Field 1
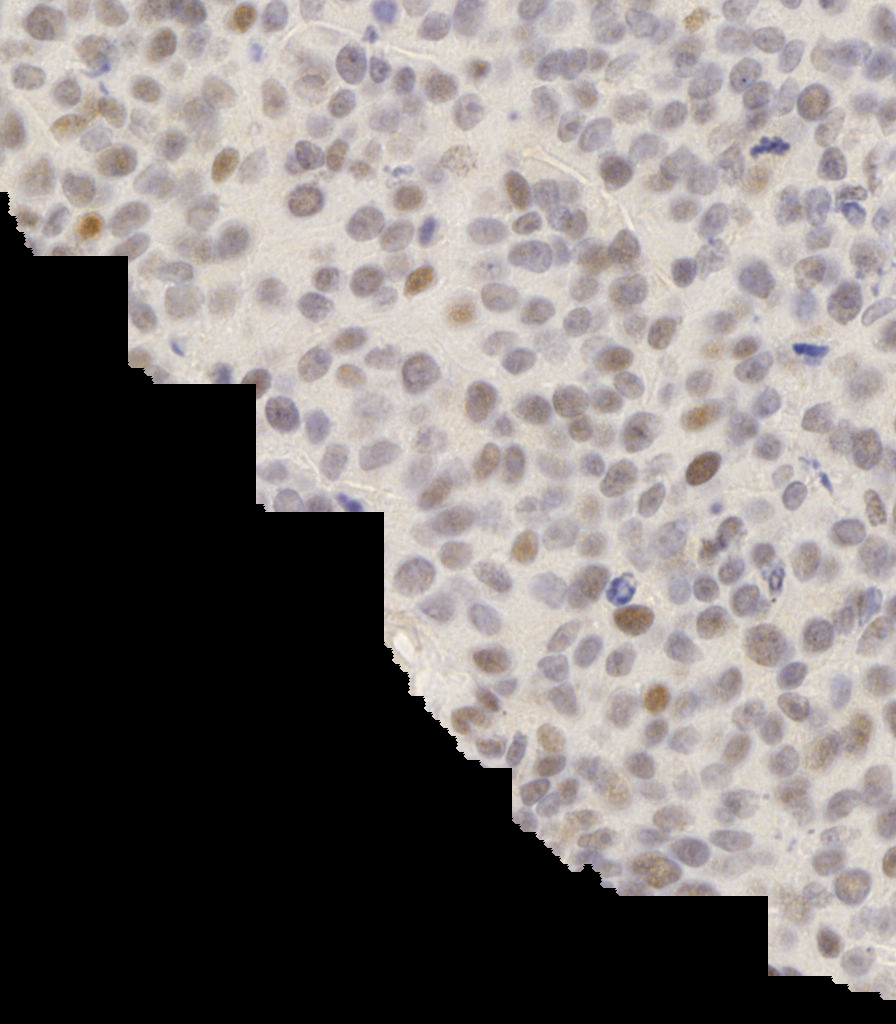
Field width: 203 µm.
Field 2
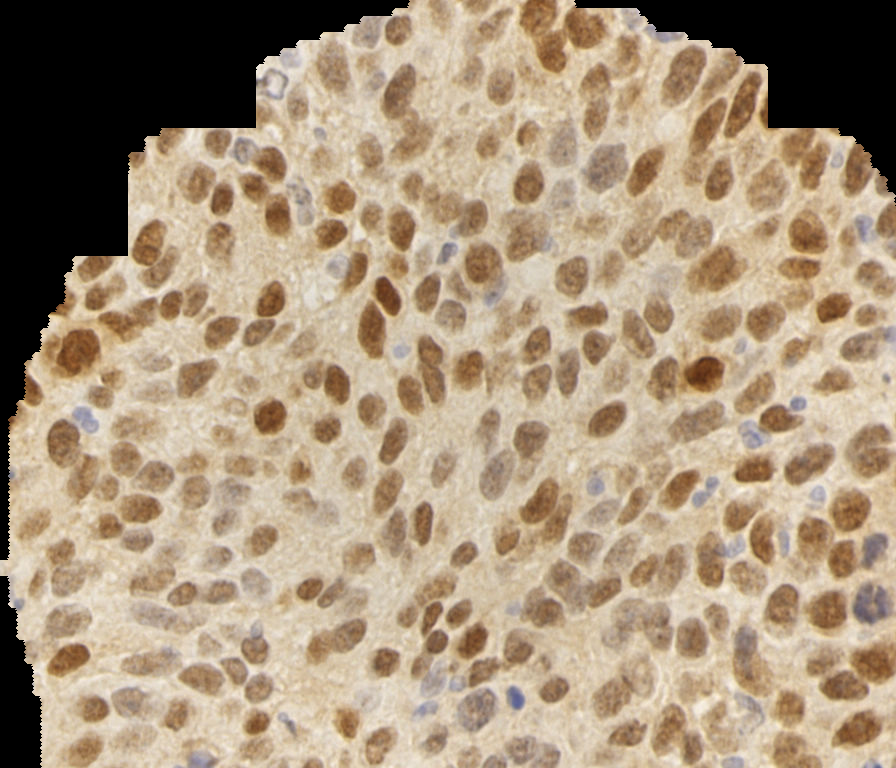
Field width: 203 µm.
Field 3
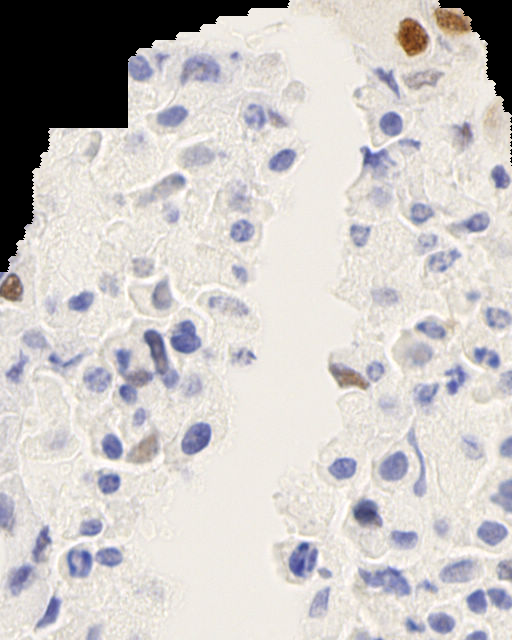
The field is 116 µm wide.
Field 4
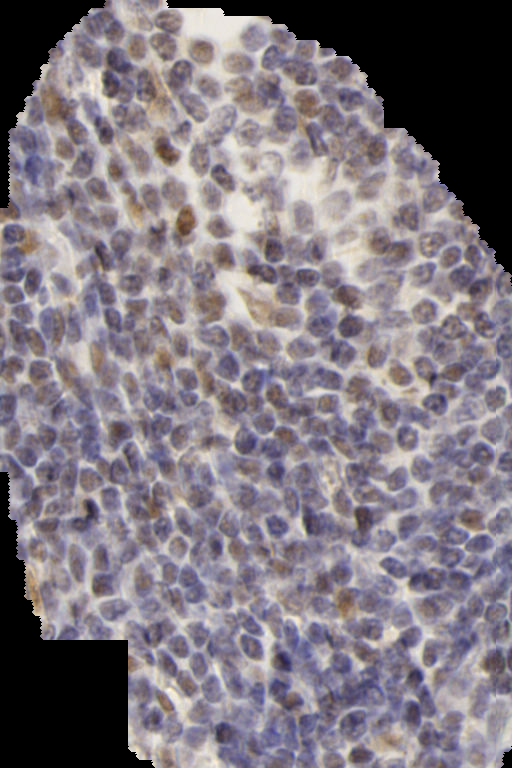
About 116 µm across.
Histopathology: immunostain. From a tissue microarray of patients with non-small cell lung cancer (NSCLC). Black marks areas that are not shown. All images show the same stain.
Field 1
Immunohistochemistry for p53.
{"tissue": "tumor"}
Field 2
{"tissue": "tumor"}
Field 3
{"tissue": "stroma"}
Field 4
{"tissue": "immune cells"}